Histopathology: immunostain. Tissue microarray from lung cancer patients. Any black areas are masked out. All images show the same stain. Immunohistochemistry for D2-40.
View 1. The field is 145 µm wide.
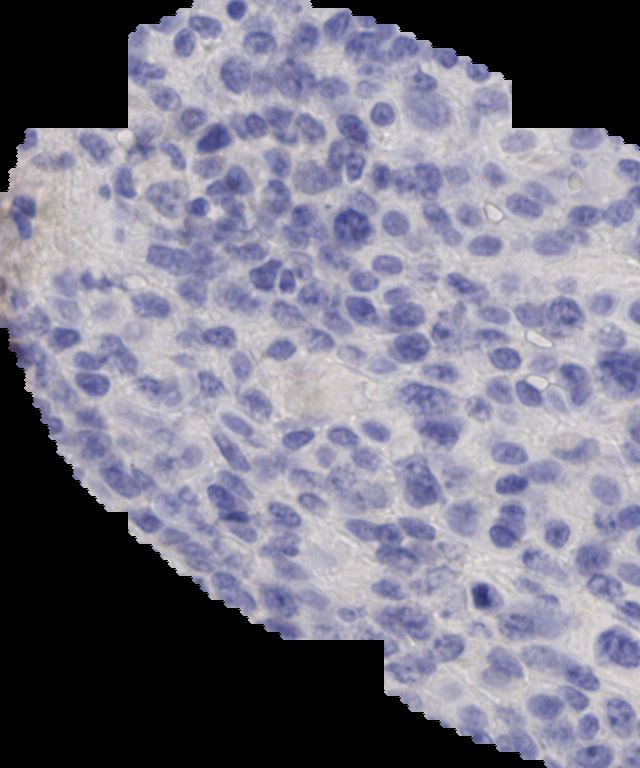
The region was marked as tumor tissue.
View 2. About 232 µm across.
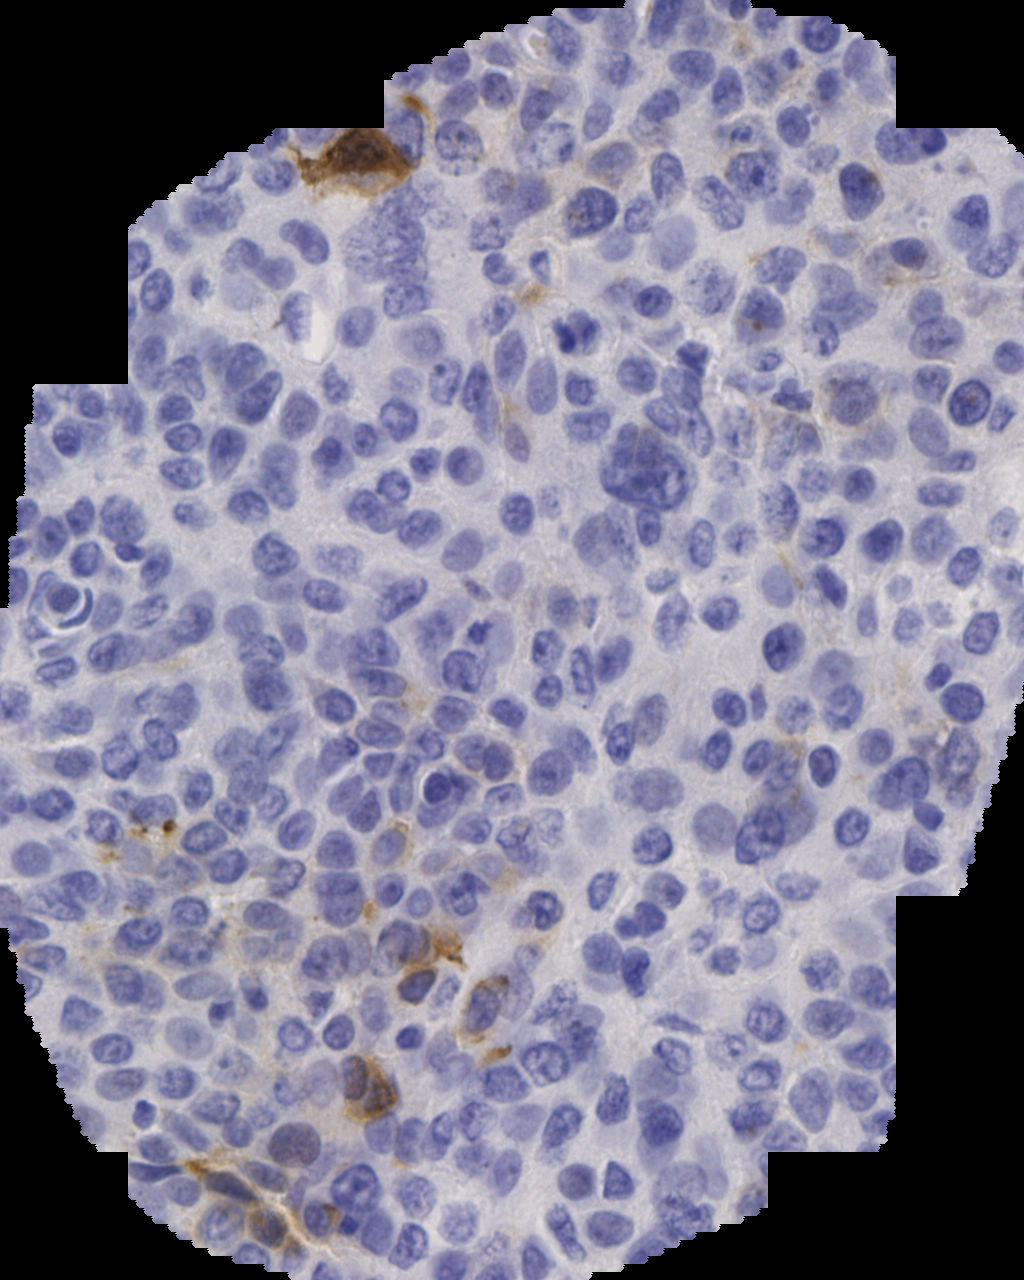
Tissue type: tumor tissue.